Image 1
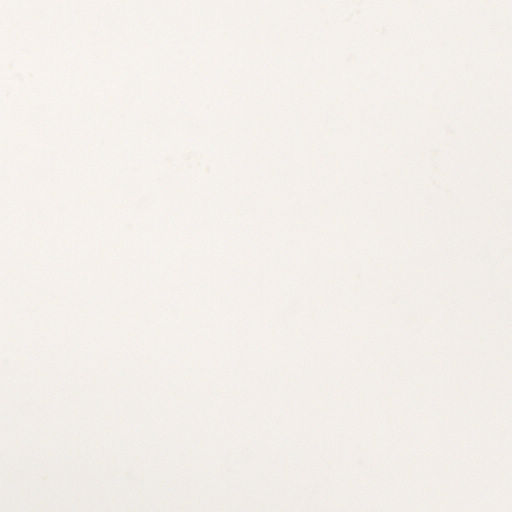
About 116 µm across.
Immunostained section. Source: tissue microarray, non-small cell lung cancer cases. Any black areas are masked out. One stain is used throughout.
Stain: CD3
Tissue: background
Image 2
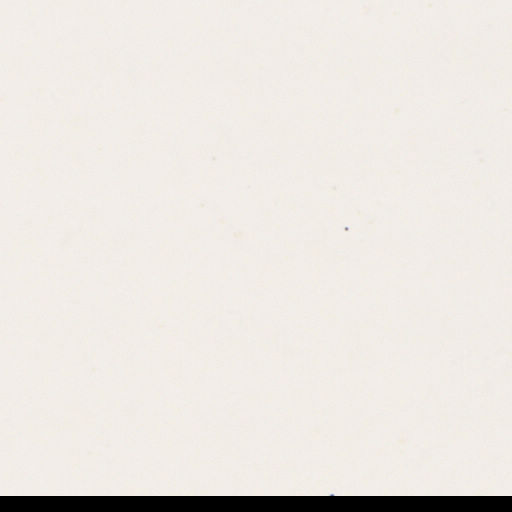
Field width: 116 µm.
Tissue: background
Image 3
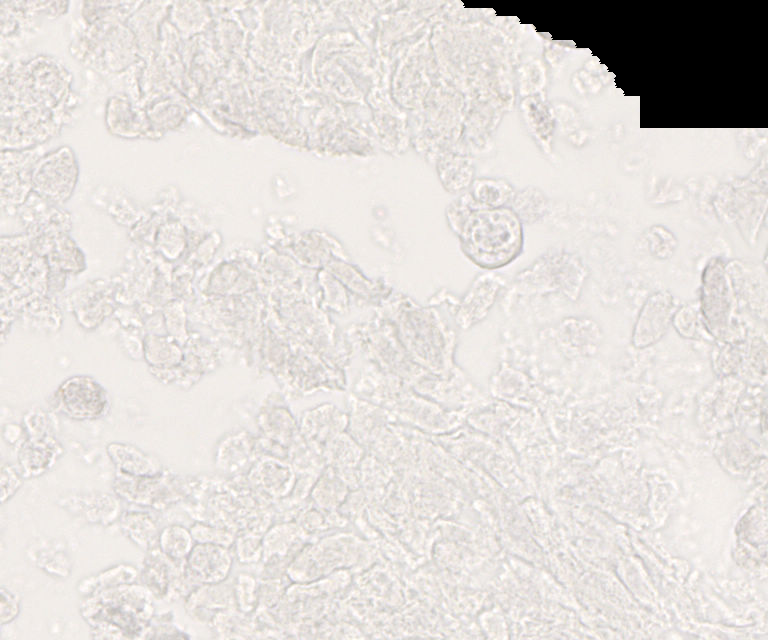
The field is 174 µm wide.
Tissue: necrosis
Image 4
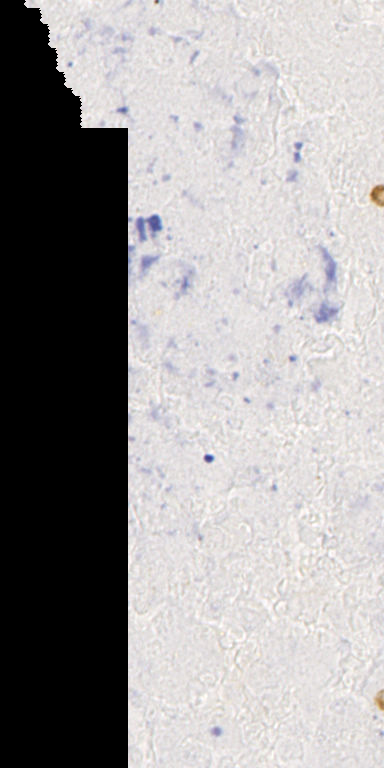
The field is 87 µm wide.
Tissue: necrosis
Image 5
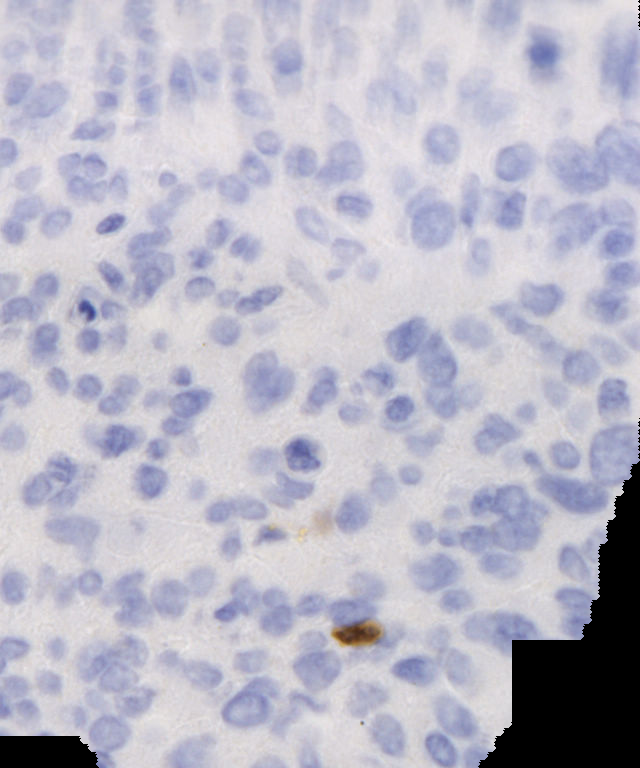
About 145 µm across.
Tissue: tumor
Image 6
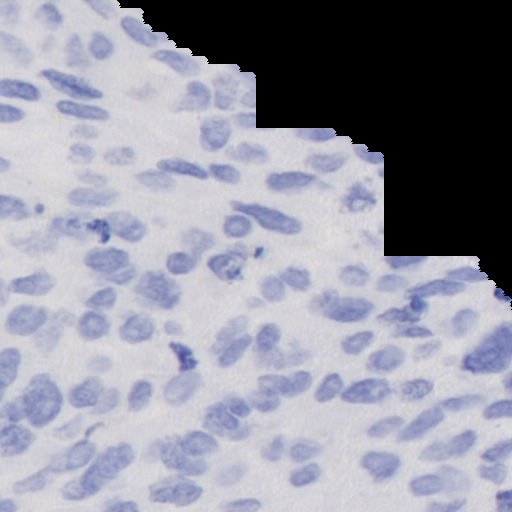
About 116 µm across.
Tissue: tumor